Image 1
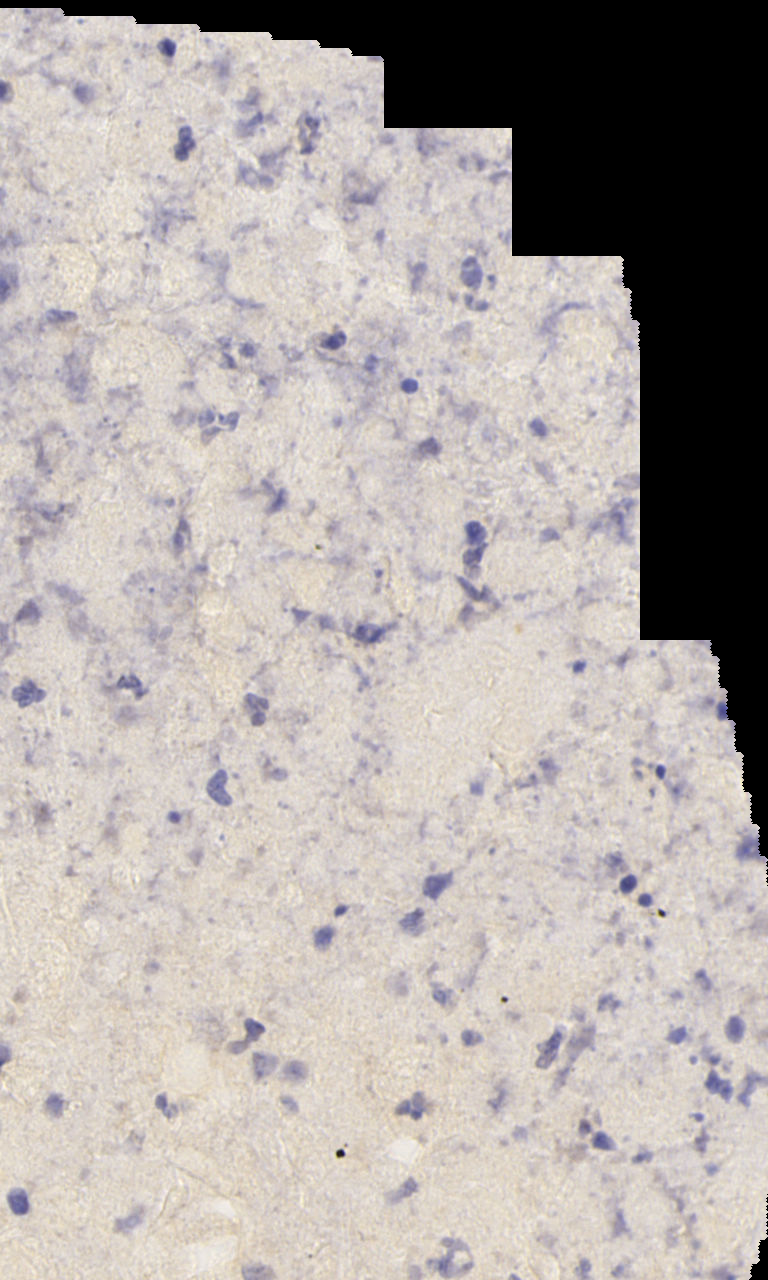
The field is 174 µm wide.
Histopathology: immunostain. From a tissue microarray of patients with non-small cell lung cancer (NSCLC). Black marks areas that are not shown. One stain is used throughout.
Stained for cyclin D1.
This field shows necrosis.
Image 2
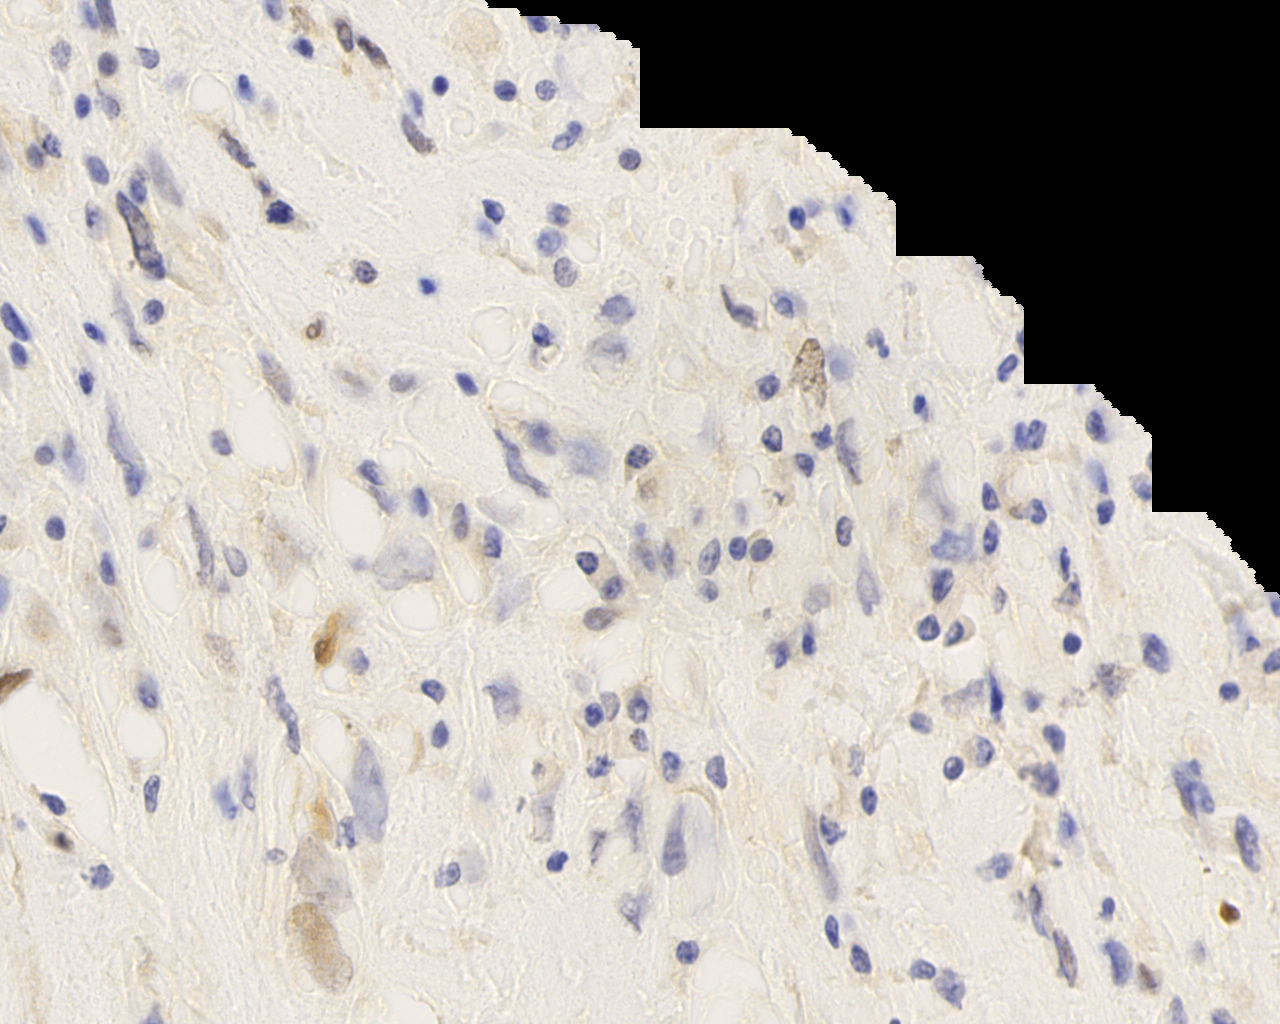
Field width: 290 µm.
Predominantly stromal tissue.